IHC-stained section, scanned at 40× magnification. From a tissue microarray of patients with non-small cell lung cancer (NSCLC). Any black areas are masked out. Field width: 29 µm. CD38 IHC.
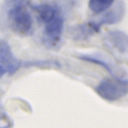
Alveolar tissue.